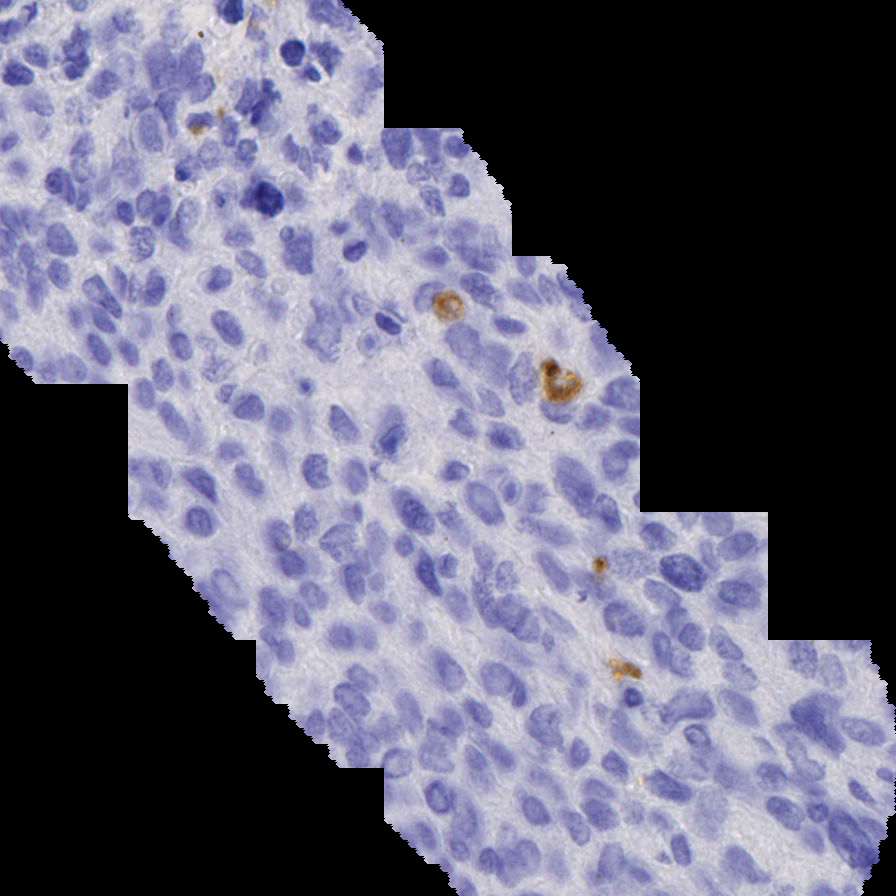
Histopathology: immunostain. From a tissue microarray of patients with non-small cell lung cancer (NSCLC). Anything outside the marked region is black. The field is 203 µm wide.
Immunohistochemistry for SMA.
{"tissue": "tumor"}